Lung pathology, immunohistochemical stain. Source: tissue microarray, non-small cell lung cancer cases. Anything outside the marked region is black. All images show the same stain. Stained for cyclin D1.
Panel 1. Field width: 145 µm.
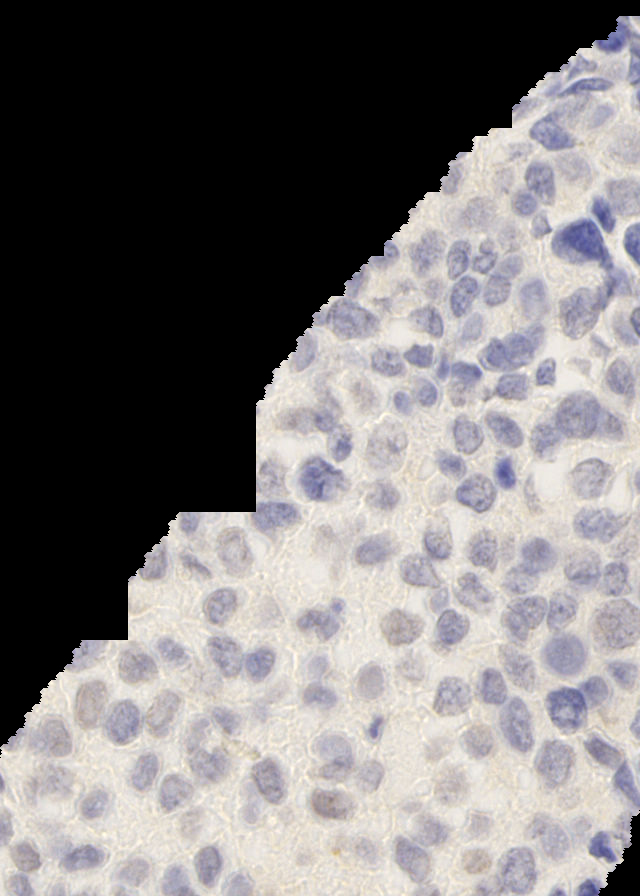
Tumor cells.
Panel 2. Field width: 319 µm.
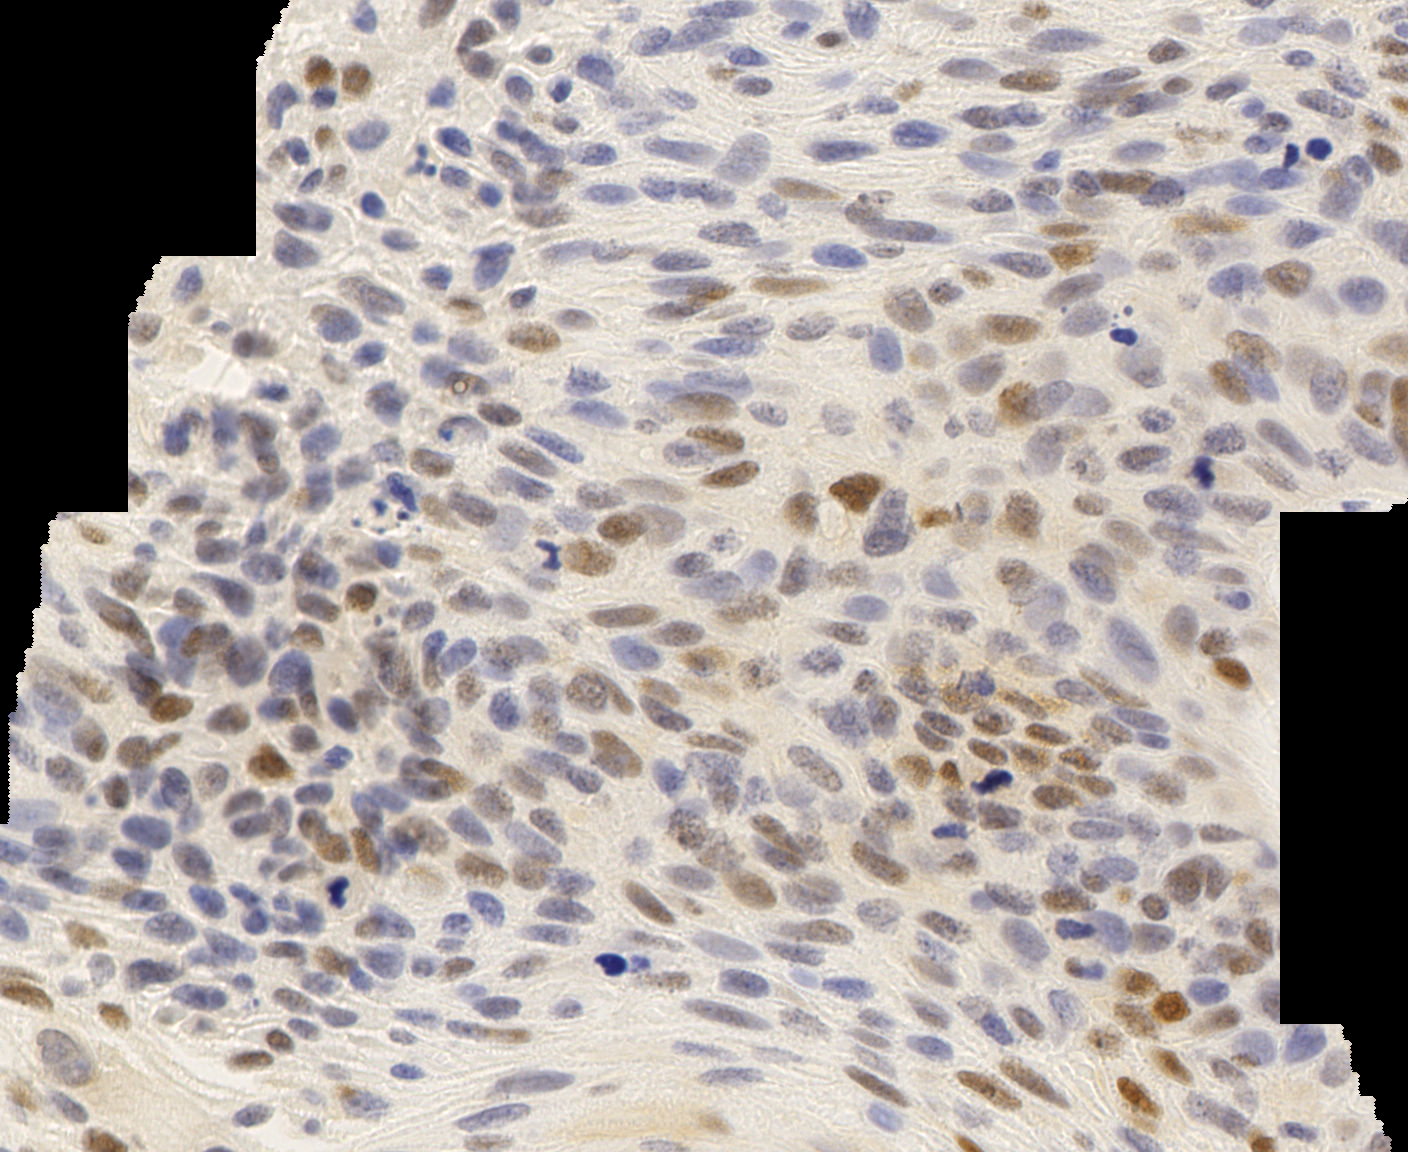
Tumor cells.
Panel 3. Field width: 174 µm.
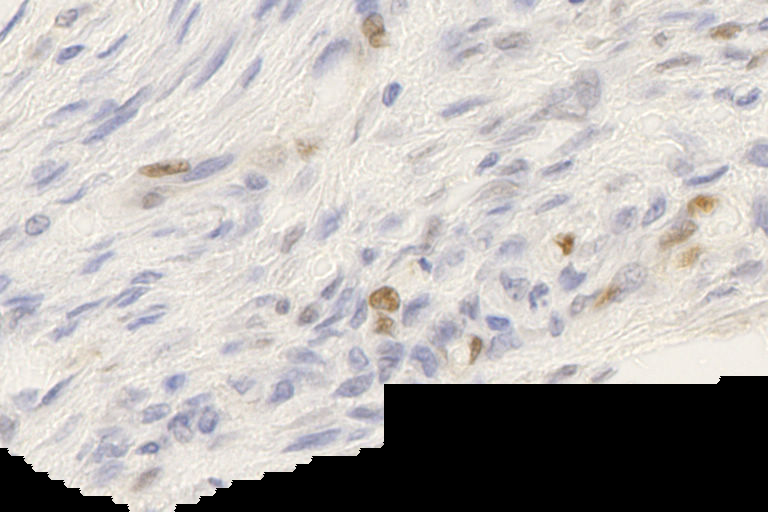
Stromal tissue.